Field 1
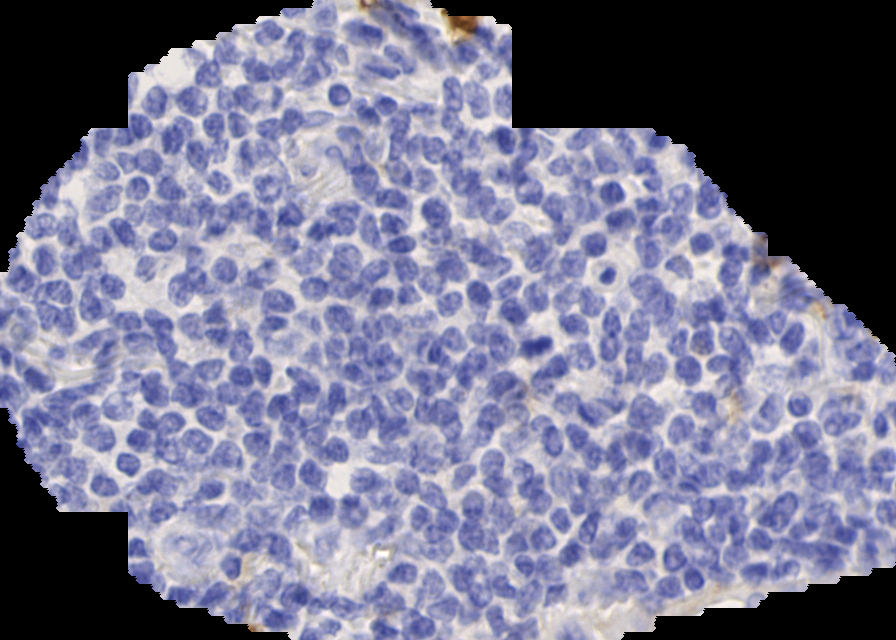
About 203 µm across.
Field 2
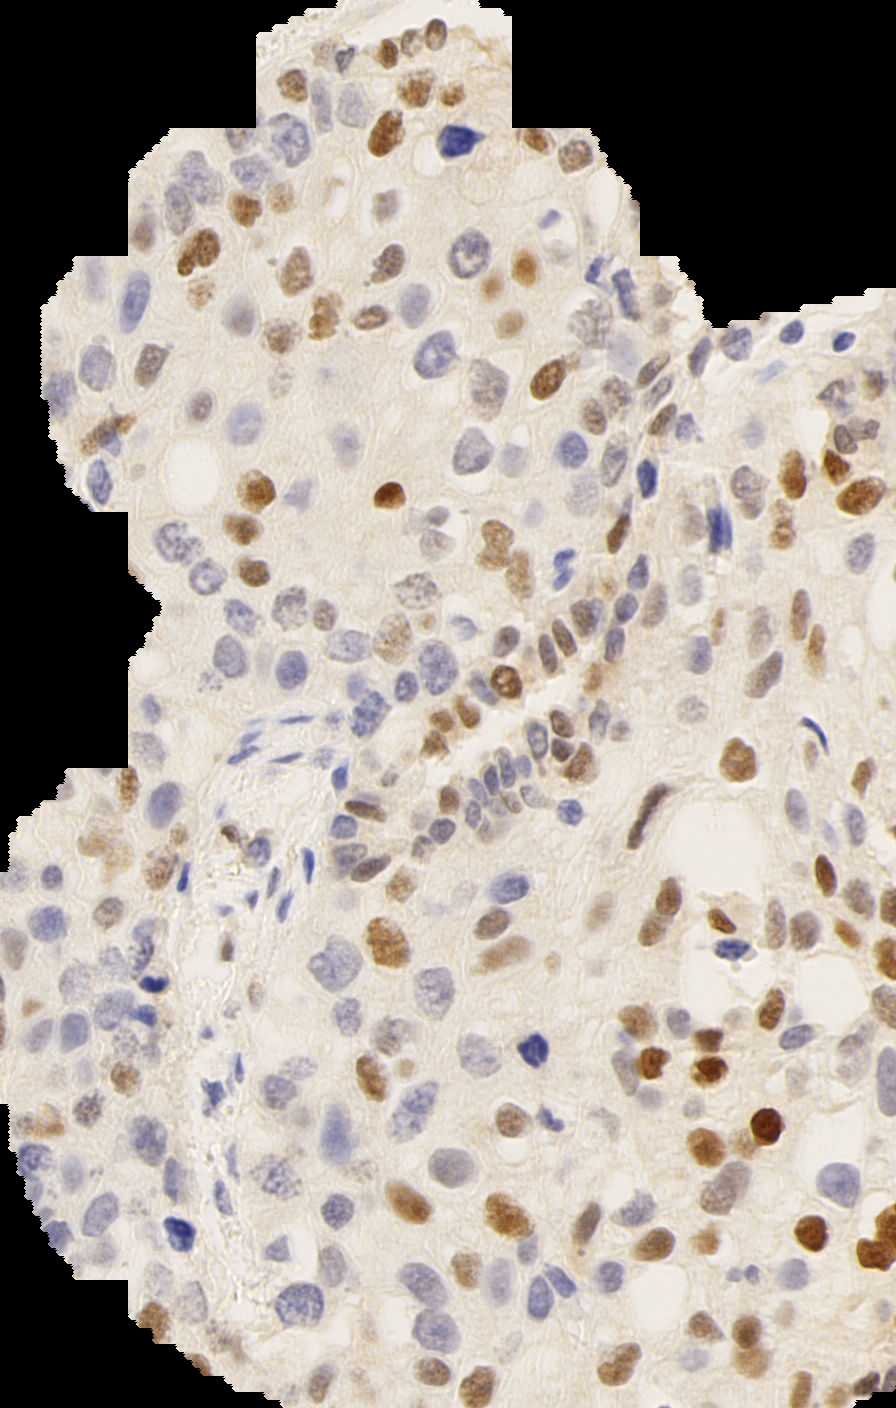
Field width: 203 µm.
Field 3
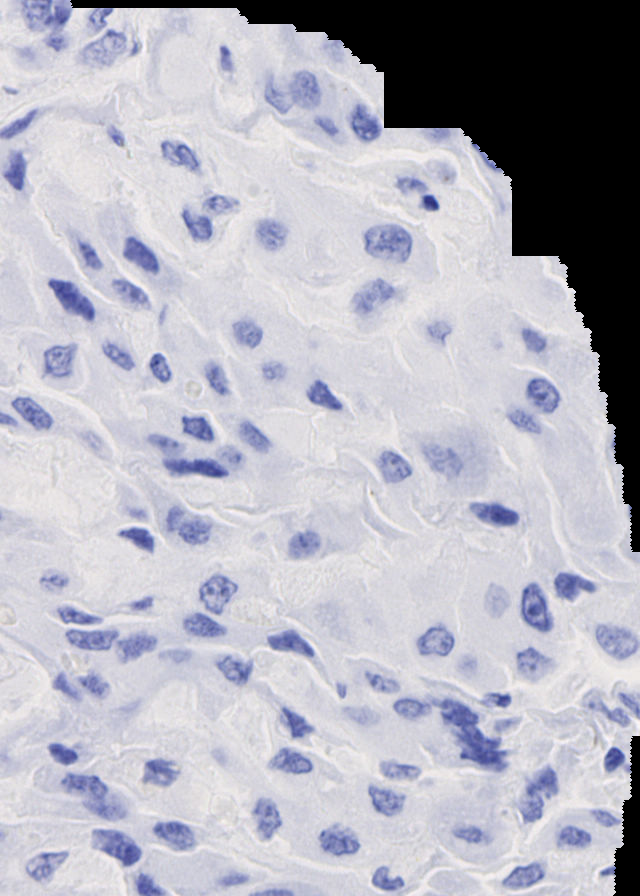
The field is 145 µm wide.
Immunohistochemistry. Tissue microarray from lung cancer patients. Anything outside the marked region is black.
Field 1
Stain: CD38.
The field consists mainly of immune cells.
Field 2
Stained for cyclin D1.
Predominantly tumor.
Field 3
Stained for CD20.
The region was marked as tumor.